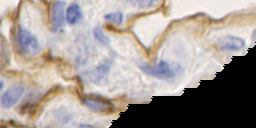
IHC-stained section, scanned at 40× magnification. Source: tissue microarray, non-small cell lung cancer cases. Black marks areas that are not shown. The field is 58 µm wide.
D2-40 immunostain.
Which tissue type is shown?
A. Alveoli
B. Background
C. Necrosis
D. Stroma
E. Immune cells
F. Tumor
A. Alveoli